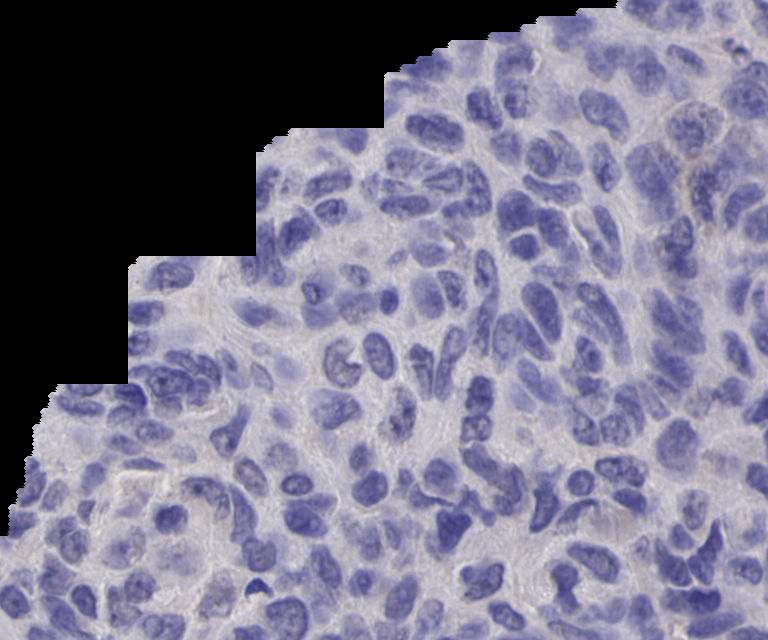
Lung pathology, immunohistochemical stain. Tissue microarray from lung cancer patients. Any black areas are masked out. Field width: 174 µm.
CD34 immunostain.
Tumor tissue.